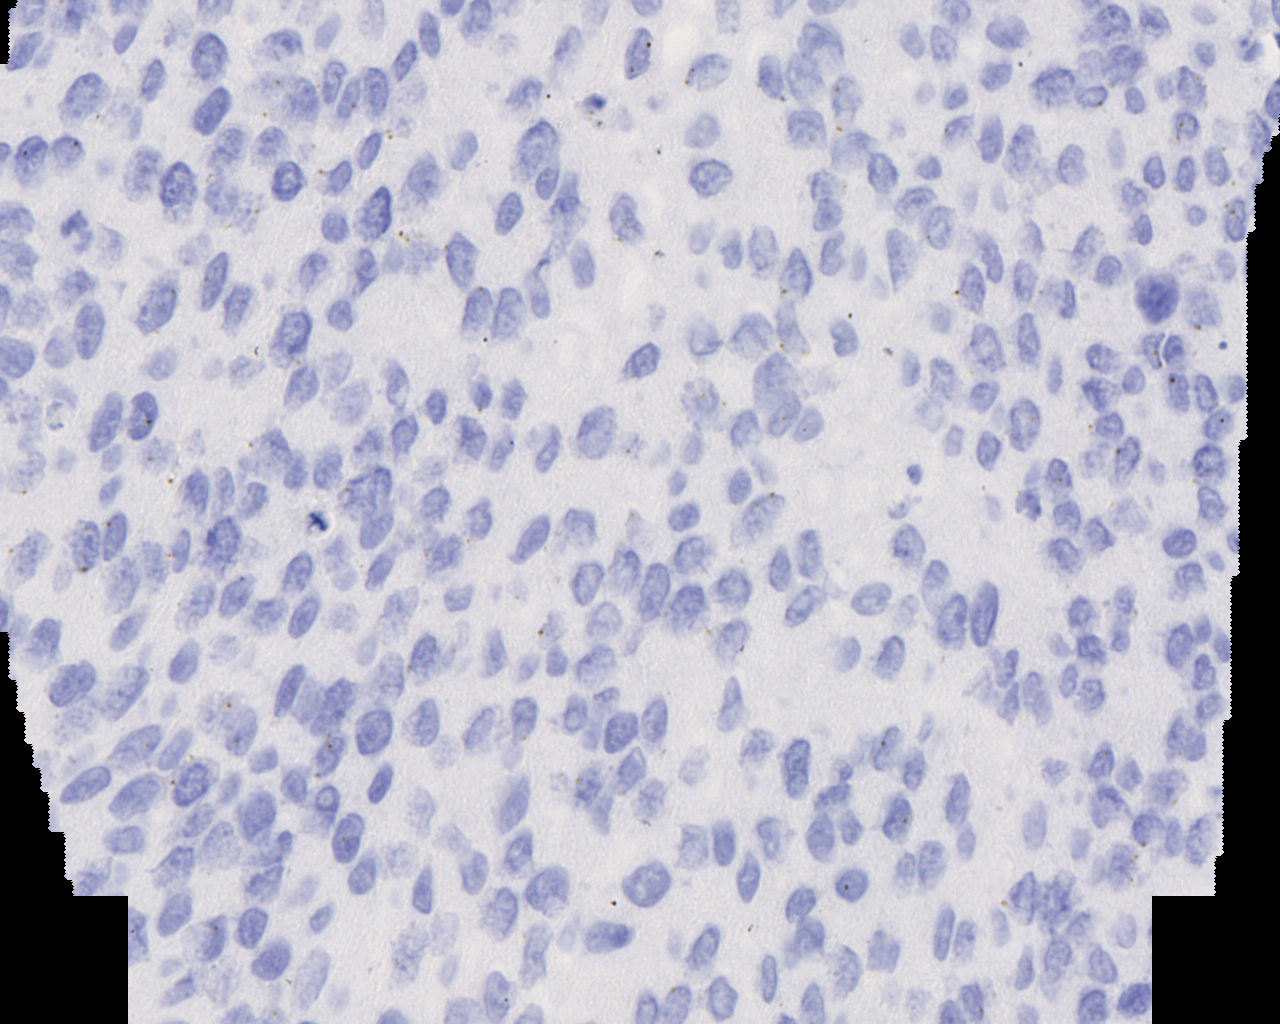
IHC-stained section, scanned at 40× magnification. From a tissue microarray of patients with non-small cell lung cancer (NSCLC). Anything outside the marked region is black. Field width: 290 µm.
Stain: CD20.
Predominantly tumor.